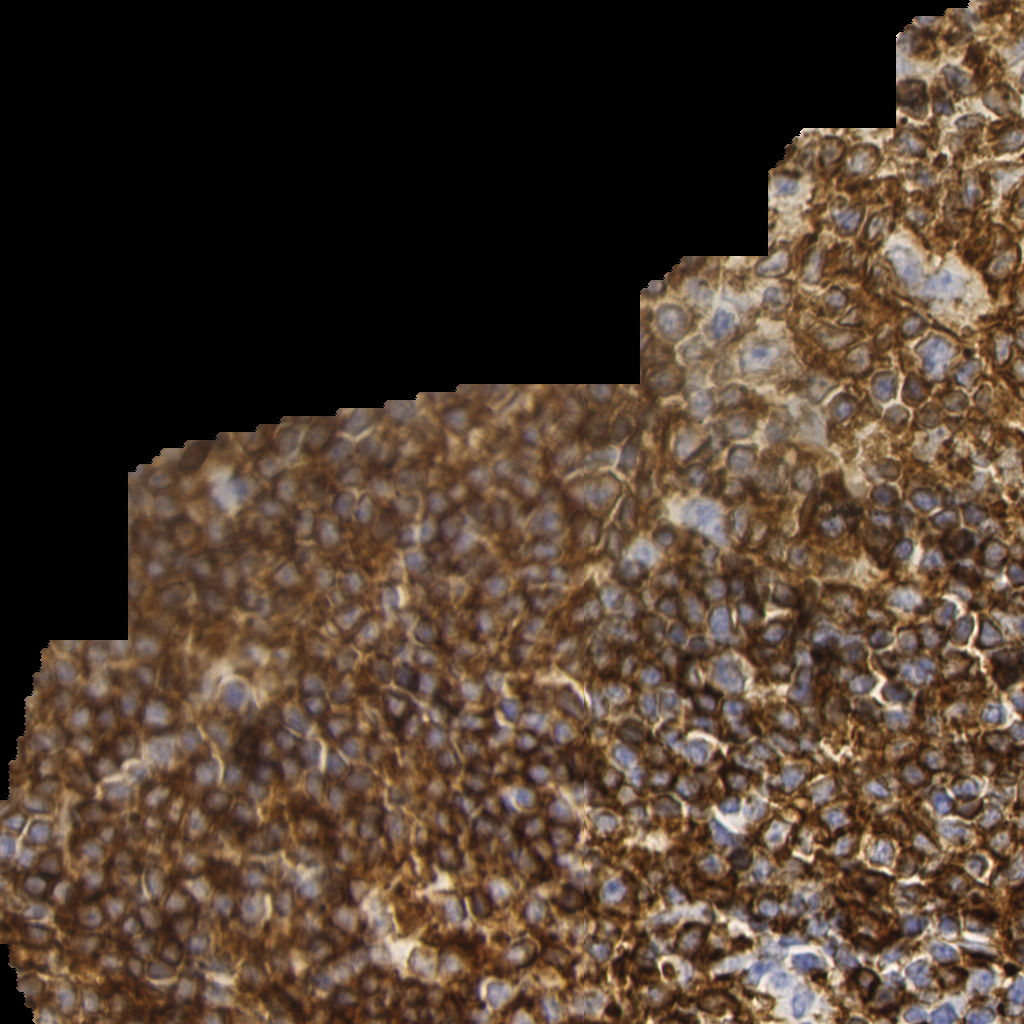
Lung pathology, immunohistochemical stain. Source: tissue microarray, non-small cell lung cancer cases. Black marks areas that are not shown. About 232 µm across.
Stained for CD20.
Immune cells.